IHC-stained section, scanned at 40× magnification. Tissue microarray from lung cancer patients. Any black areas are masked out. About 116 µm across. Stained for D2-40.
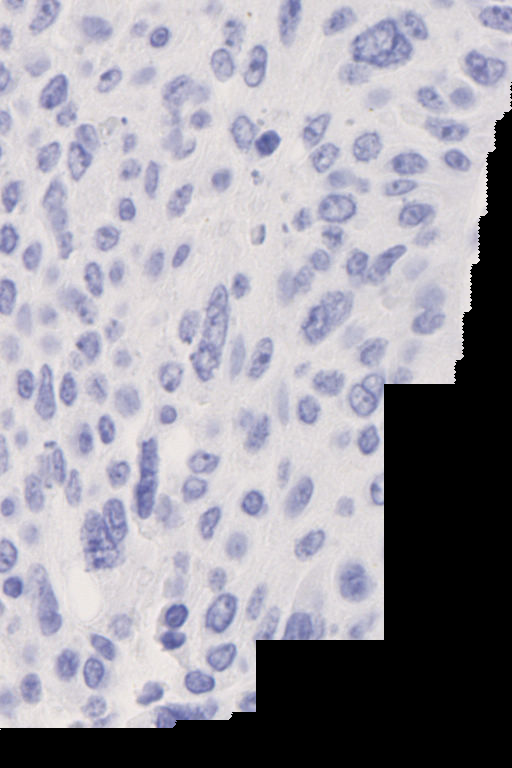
Tissue: tumor